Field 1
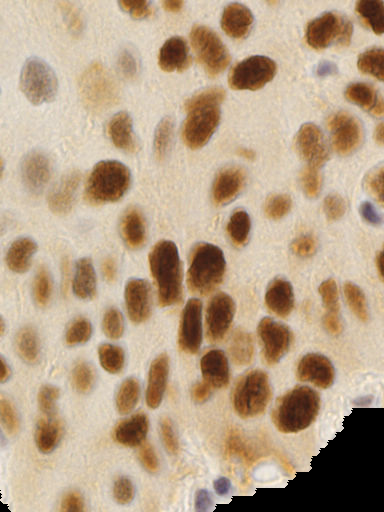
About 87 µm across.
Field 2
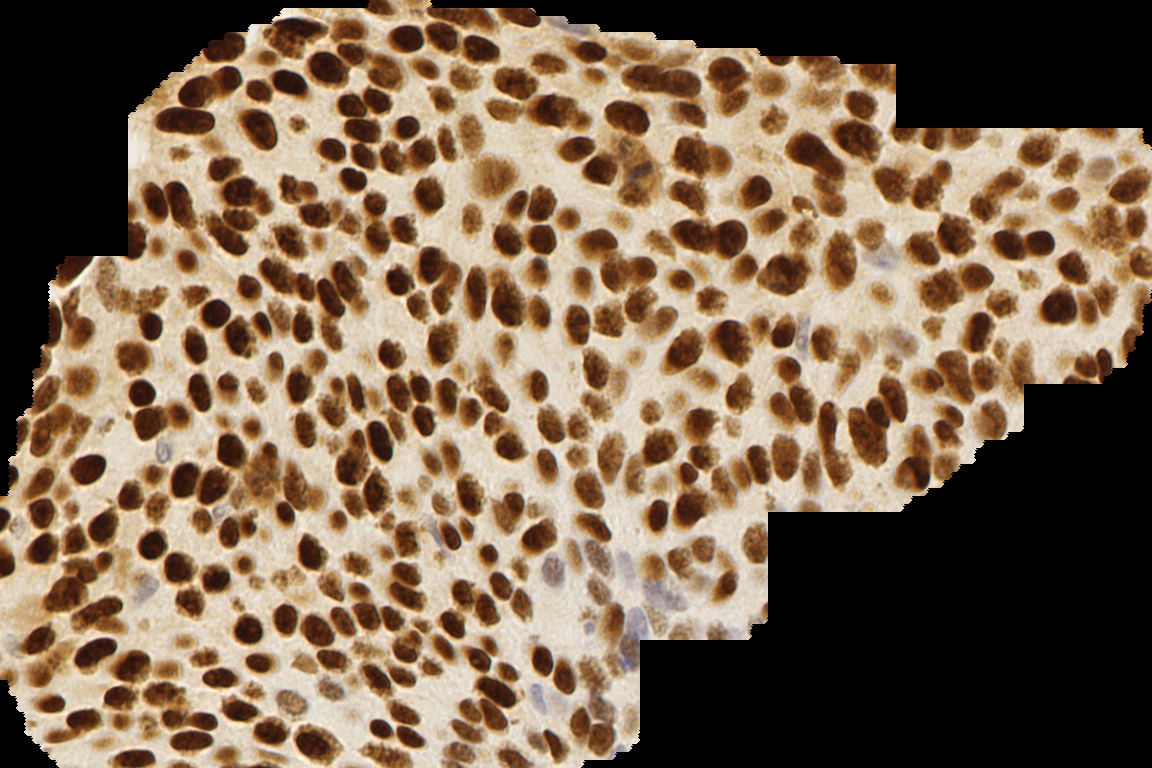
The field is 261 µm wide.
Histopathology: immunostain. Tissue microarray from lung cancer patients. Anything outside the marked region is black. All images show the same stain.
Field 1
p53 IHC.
The field consists mainly of tumor cells.
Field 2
Tumor cells.